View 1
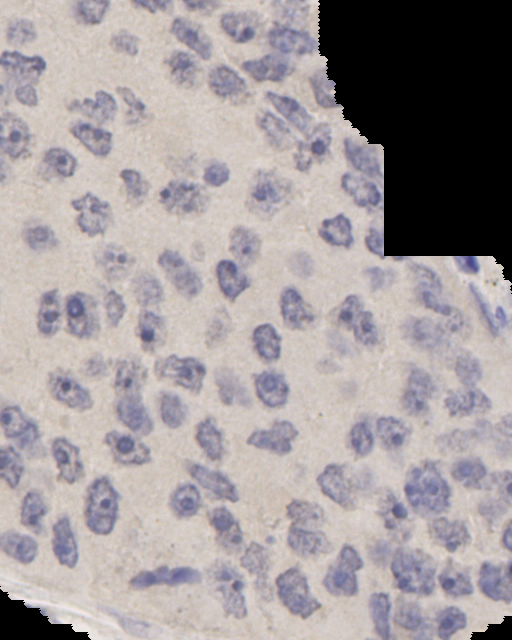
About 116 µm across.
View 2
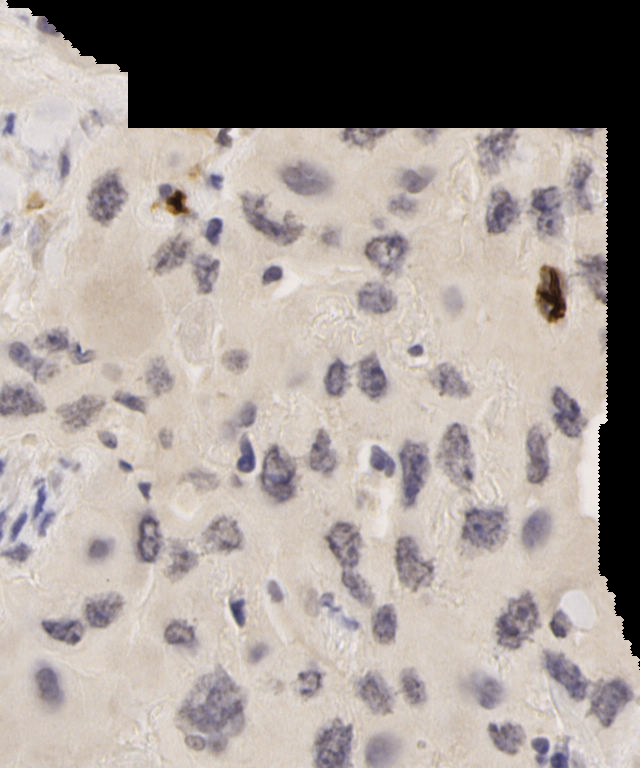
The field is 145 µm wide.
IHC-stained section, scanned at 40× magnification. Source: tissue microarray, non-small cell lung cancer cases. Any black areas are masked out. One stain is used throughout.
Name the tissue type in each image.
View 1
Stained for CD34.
Tumor tissue.
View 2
Tumor tissue.